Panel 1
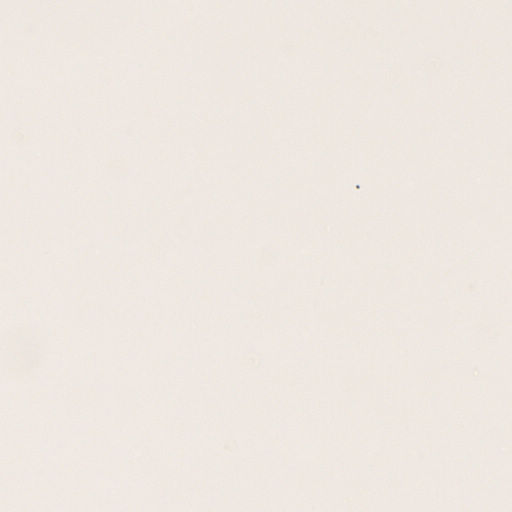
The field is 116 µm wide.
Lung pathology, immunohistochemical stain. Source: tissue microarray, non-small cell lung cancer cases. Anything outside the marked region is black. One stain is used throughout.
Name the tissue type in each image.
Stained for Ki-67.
Background.
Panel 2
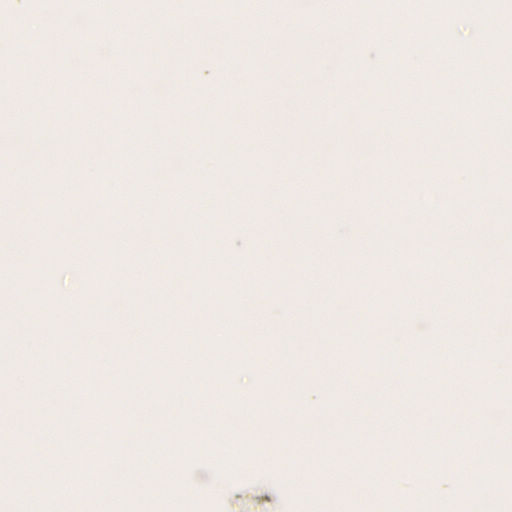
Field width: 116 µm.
Background.
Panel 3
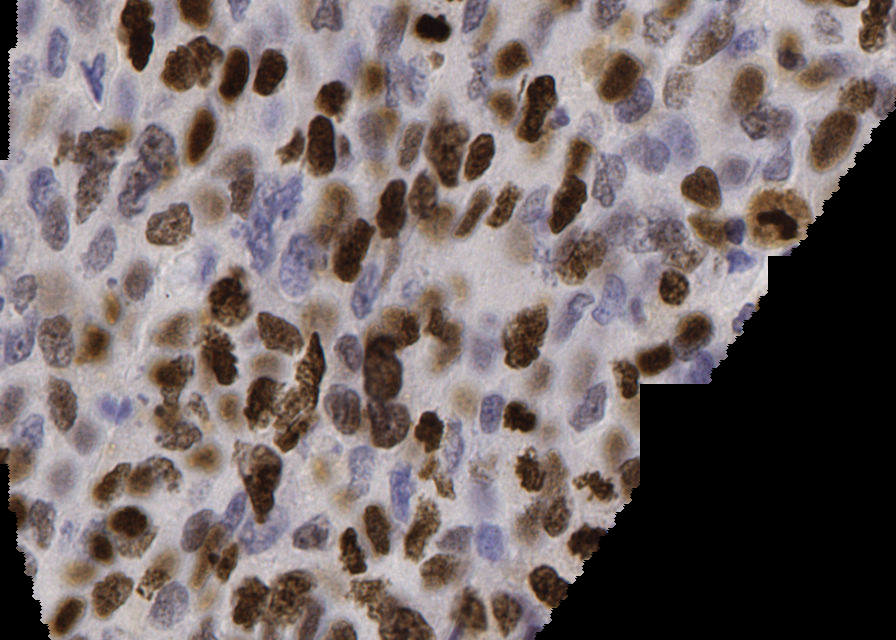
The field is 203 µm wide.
Tumor cells.